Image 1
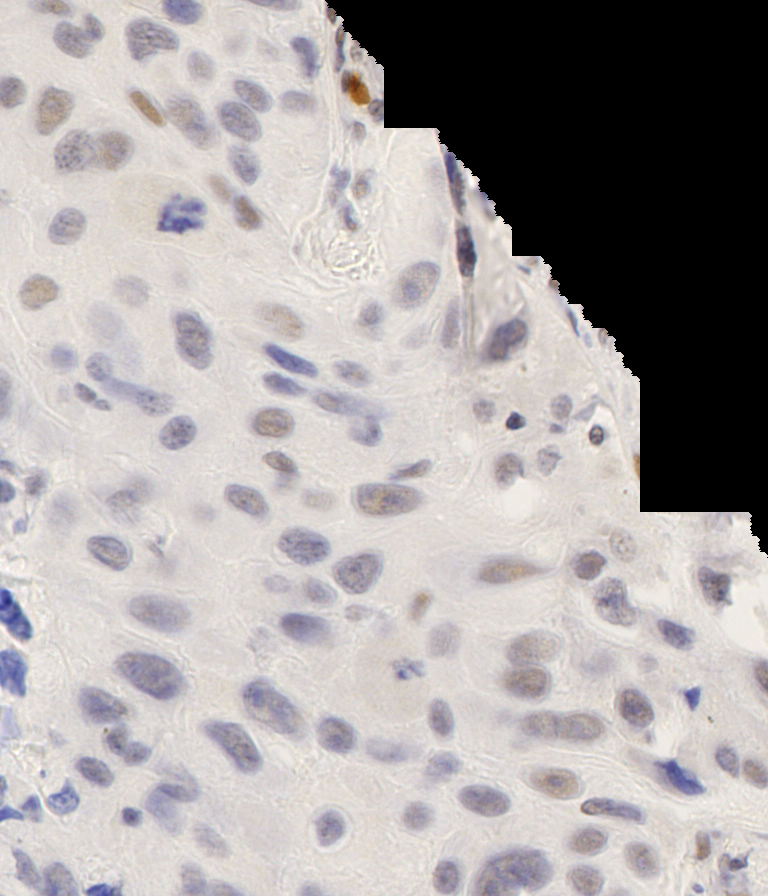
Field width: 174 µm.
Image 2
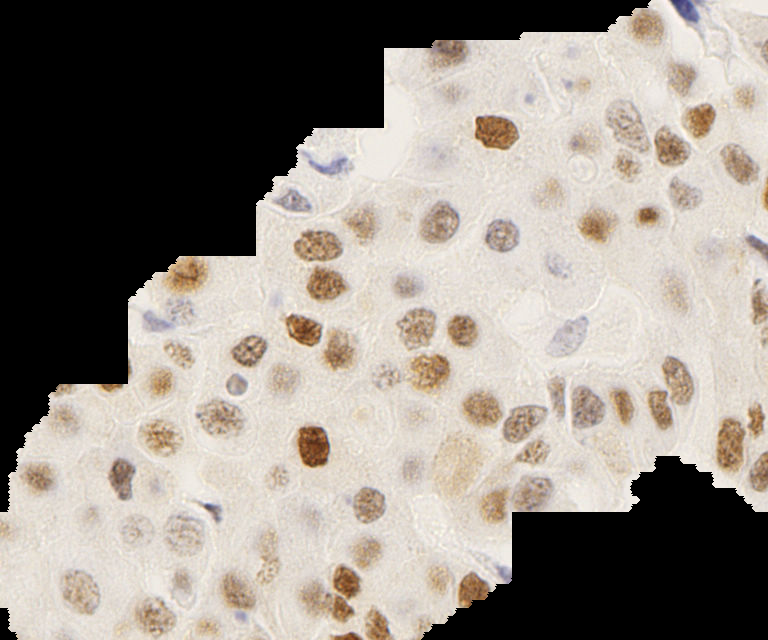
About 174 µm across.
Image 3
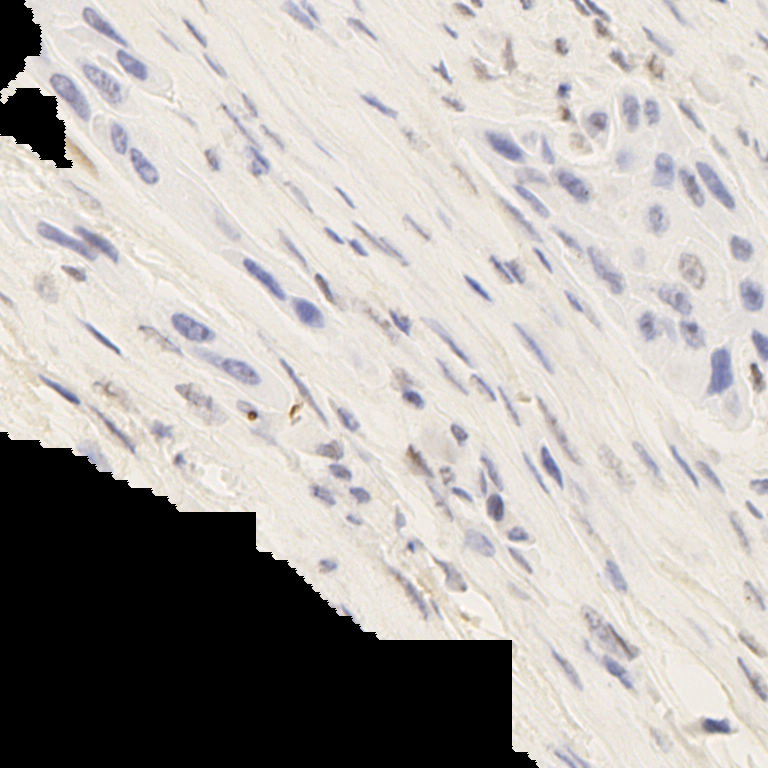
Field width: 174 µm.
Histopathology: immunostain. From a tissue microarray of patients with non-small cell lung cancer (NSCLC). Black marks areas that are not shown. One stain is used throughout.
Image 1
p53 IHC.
{"tissue": "tumor"}
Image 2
{"tissue": "tumor"}
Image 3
{"tissue": "stroma"}